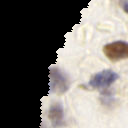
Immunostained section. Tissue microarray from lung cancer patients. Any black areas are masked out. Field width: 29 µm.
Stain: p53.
Predominantly alveoli.